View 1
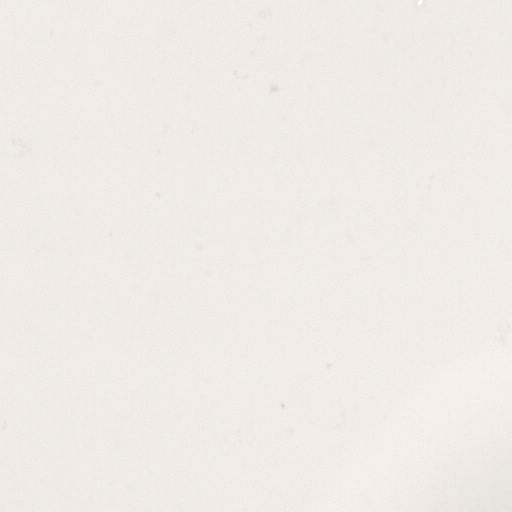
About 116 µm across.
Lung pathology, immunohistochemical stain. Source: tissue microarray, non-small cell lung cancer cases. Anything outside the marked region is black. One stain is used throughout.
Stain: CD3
Tissue: background
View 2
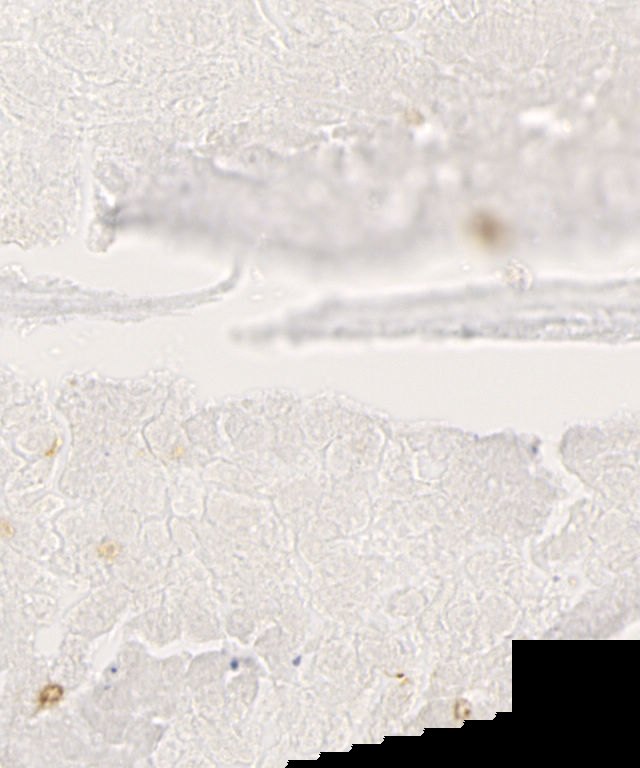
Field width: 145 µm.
Tissue: necrosis
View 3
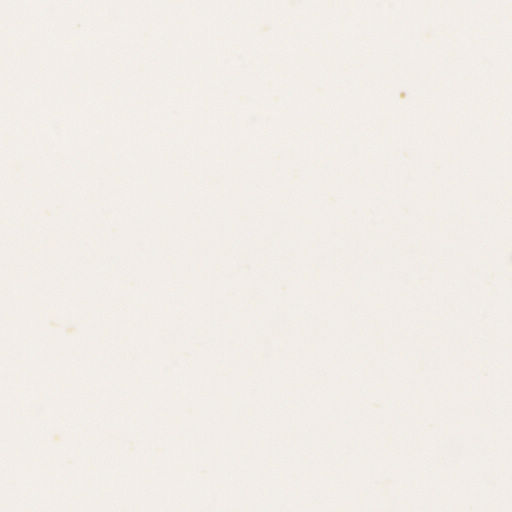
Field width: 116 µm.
Tissue: background
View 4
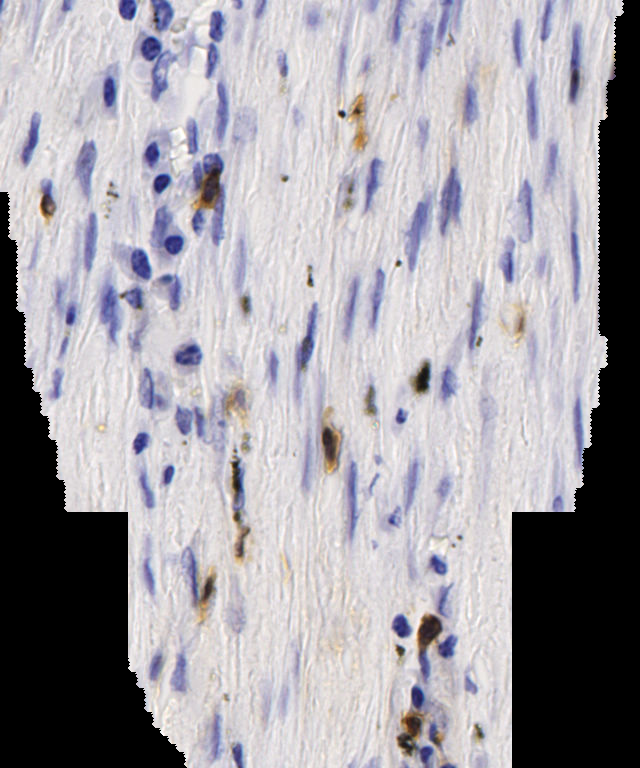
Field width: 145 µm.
Tissue: stroma